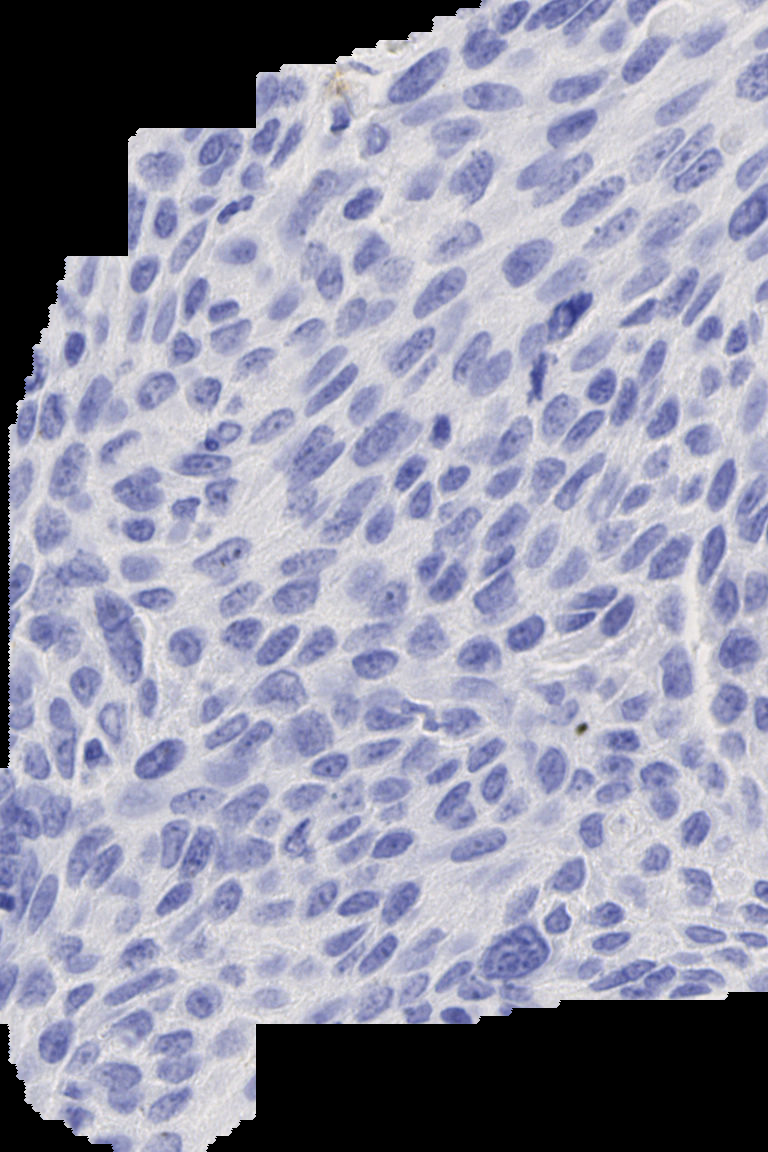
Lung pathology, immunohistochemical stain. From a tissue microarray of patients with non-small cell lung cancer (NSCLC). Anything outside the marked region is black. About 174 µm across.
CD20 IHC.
This field shows tumor cells.